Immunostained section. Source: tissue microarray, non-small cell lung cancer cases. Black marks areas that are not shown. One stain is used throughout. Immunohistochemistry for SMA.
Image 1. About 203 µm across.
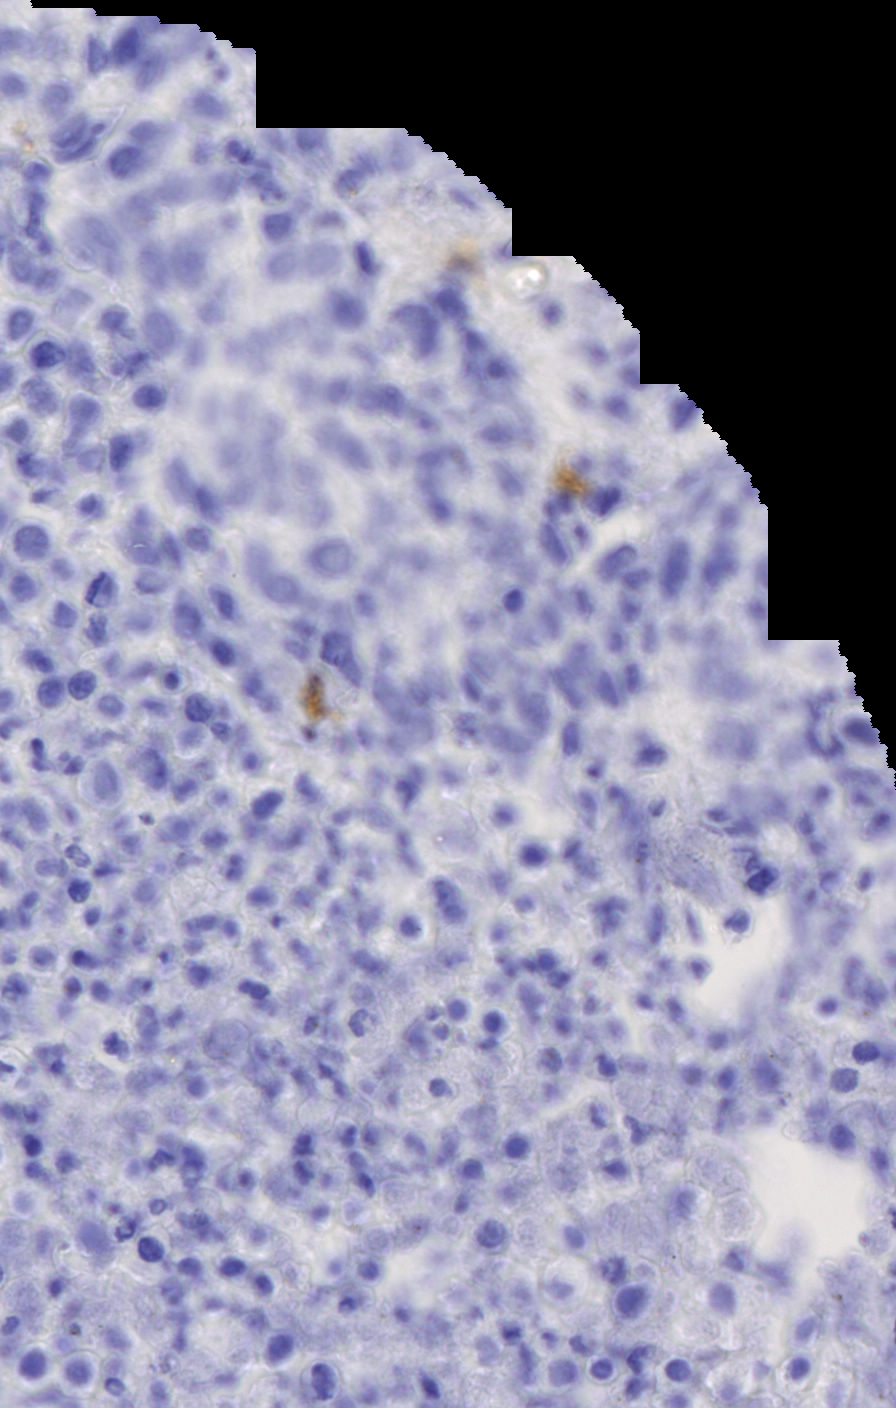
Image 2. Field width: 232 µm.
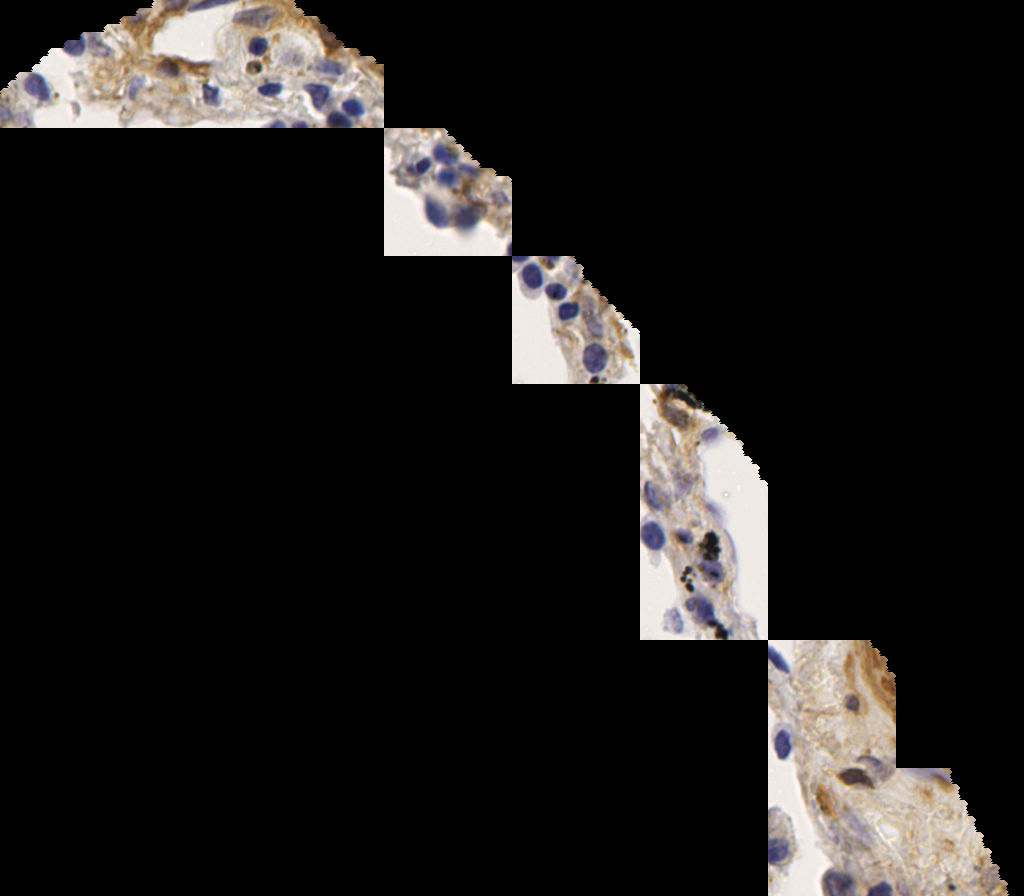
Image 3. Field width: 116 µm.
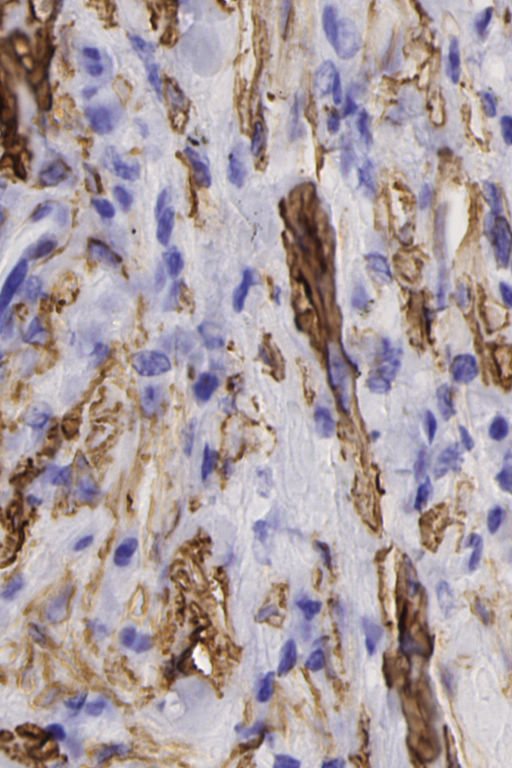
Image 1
Predominantly tumor tissue.
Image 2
The region was marked as alveolar tissue.
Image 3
The region was marked as stromal tissue.